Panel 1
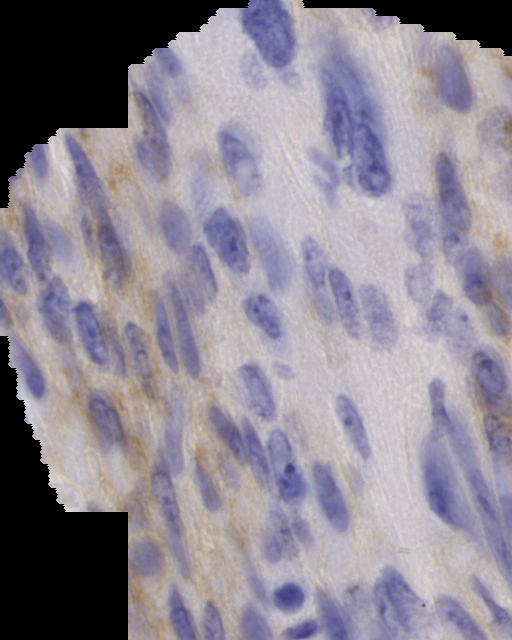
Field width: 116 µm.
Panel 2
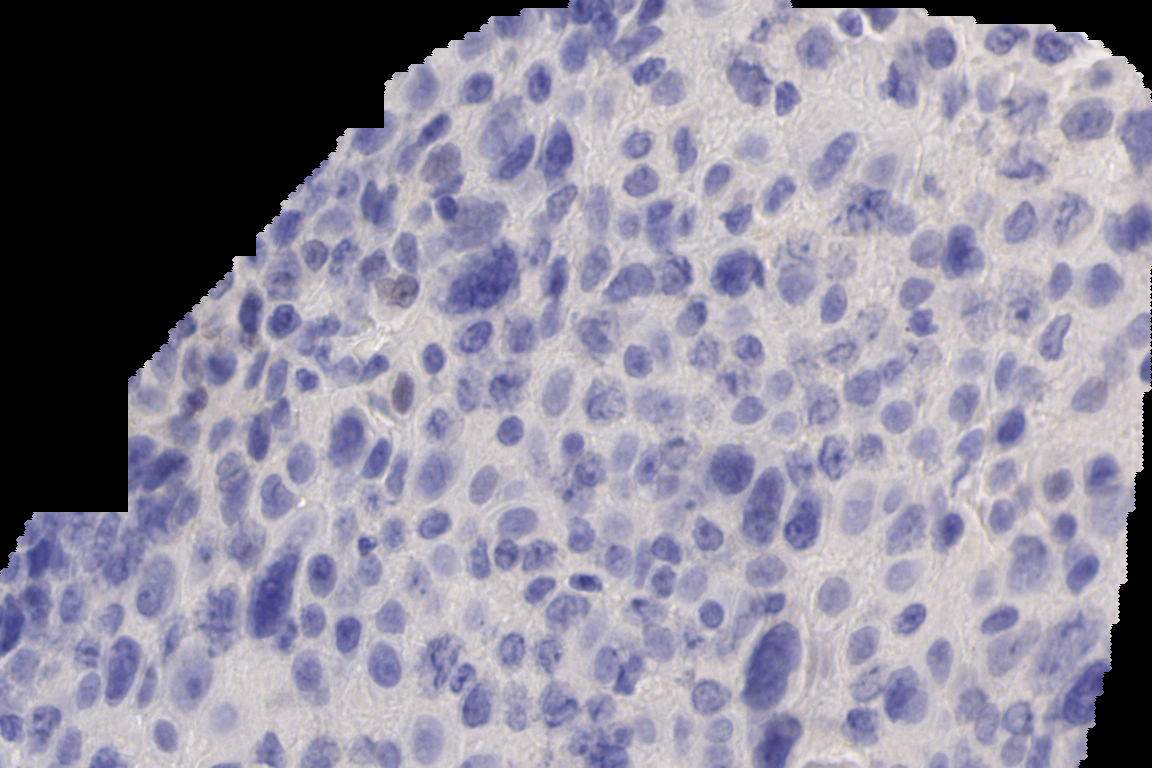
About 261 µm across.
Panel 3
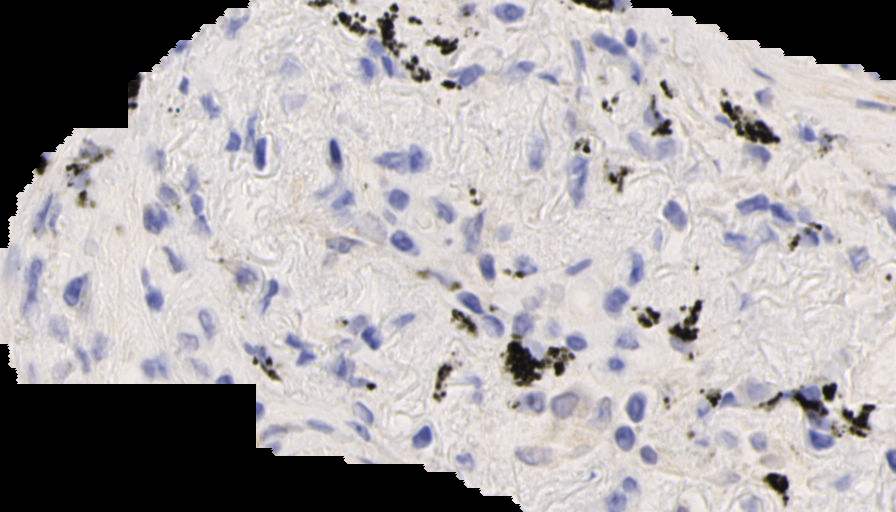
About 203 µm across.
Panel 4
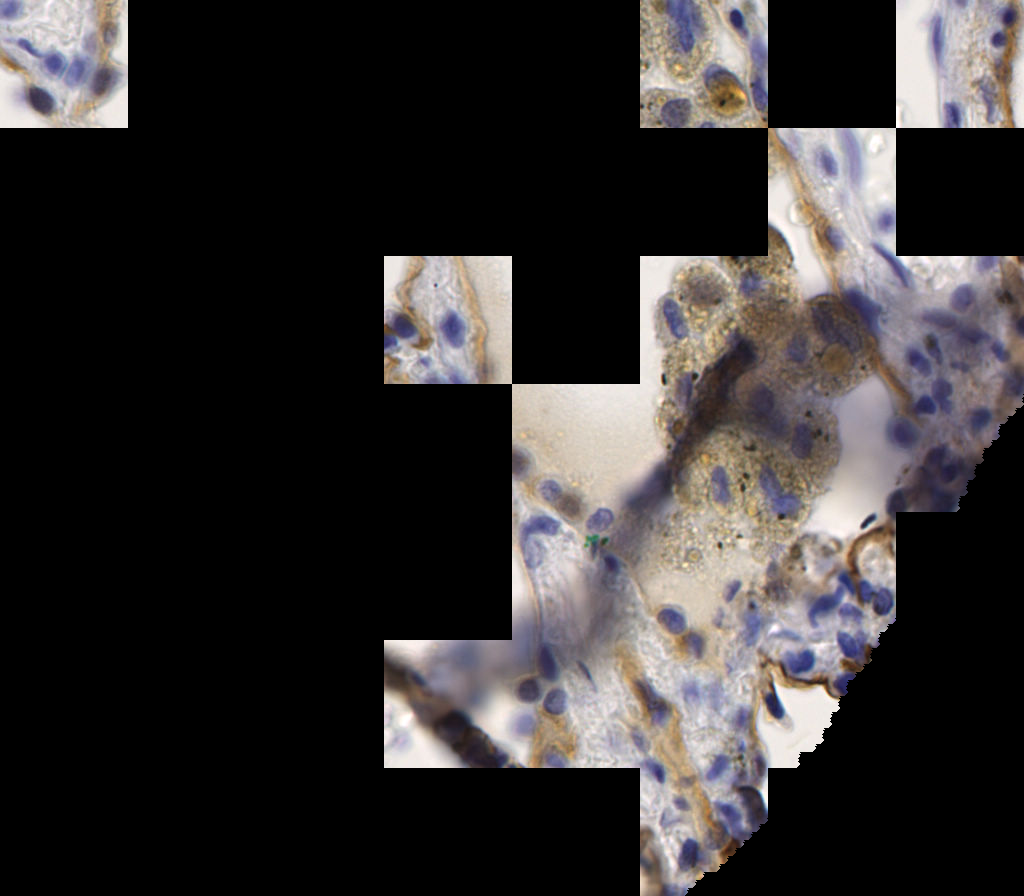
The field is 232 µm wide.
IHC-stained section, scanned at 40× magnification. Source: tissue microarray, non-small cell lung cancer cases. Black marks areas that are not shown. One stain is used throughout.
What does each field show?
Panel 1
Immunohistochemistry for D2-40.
Tumor tissue.
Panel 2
Tumor tissue.
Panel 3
Stromal tissue.
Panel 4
Alveoli.